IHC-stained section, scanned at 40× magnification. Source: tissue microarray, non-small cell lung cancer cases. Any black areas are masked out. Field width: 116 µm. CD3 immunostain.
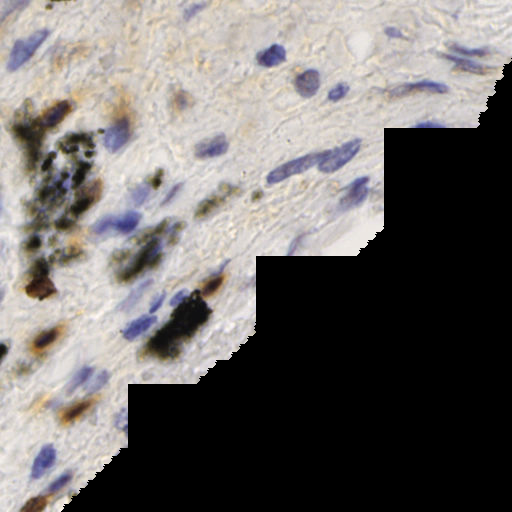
{"tissue": "immune cells"}